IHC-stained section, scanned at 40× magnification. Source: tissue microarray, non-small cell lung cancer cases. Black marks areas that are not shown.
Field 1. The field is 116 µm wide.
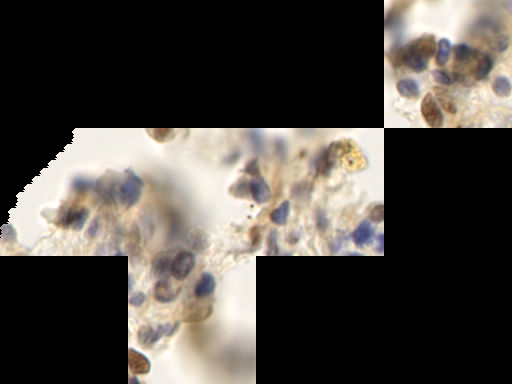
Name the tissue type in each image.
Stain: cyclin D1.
Alveoli.
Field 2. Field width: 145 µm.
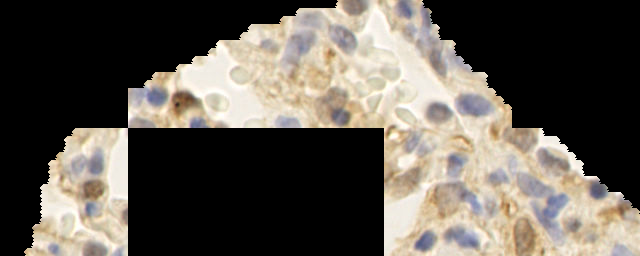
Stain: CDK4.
Alveoli.